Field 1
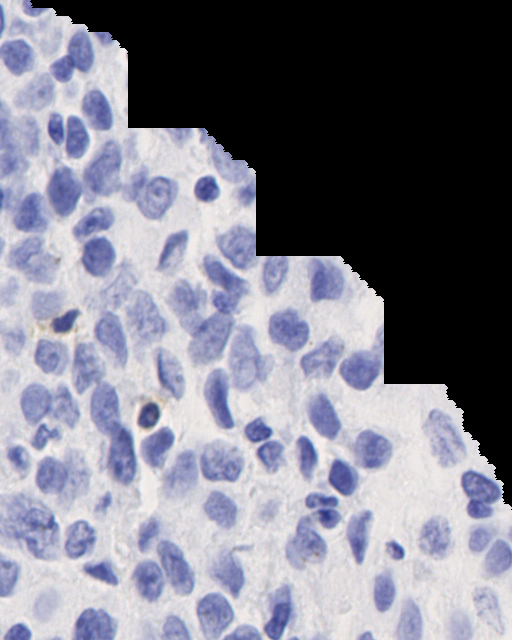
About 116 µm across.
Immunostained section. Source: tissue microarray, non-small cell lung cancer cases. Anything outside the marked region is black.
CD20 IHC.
Tumor tissue.
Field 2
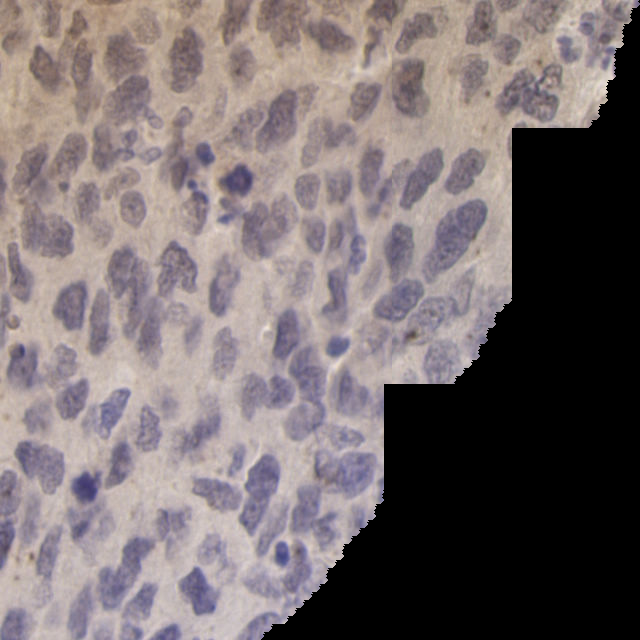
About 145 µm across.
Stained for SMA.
Predominantly tumor tissue.
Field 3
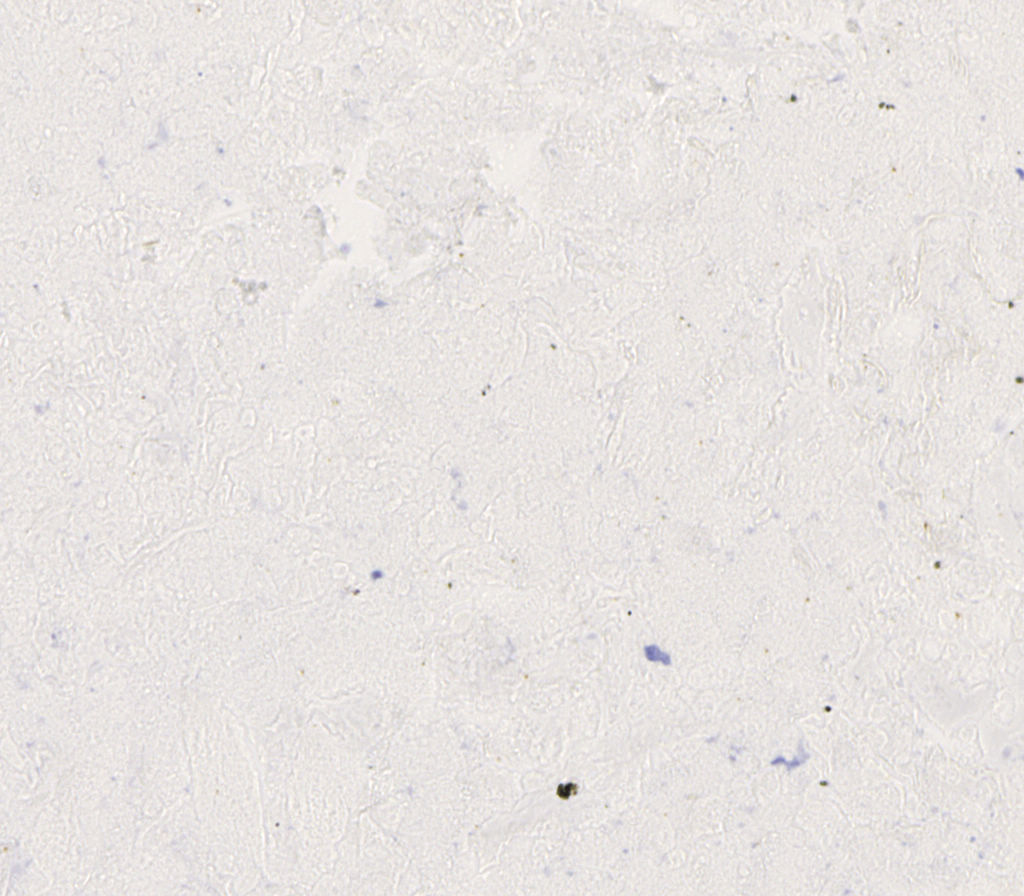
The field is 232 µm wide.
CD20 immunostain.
The field consists mainly of necrosis.